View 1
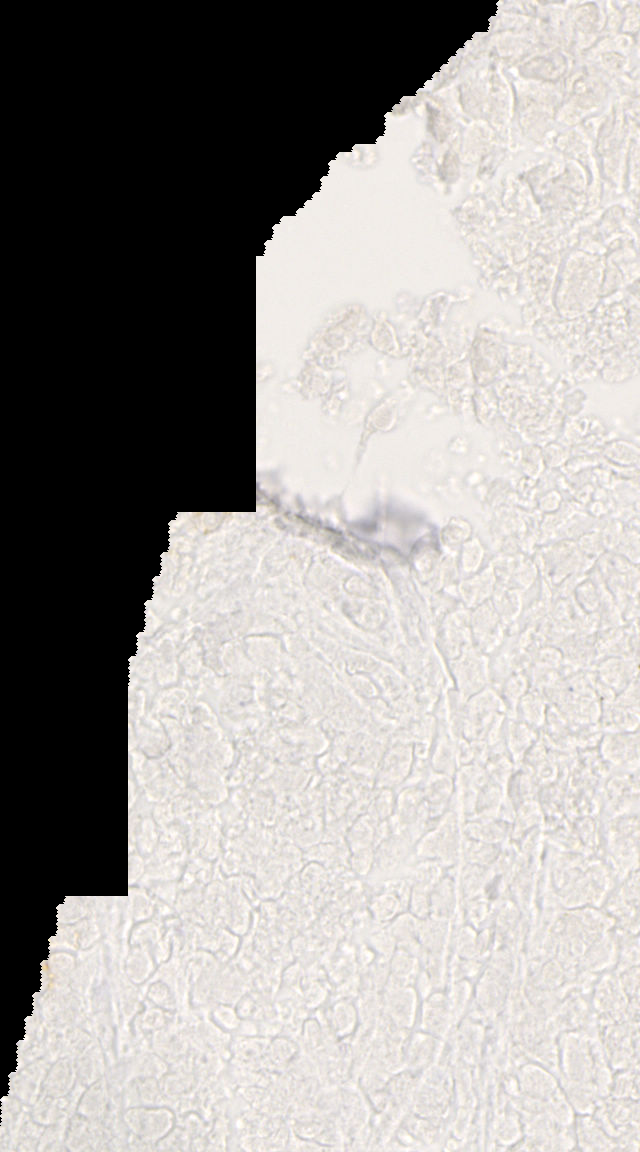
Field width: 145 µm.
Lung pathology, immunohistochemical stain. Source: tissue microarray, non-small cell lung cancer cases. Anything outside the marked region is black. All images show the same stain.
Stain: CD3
Tissue: necrosis
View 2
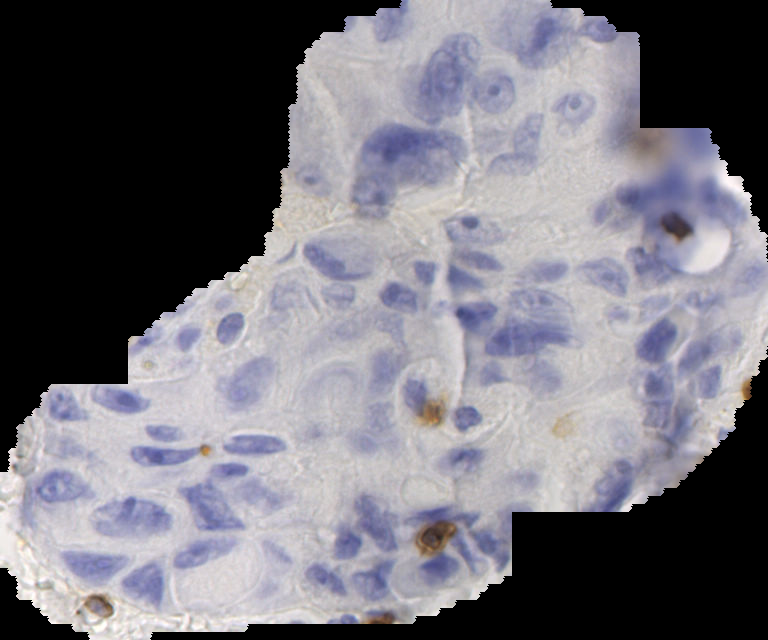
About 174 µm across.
Tissue: tumor